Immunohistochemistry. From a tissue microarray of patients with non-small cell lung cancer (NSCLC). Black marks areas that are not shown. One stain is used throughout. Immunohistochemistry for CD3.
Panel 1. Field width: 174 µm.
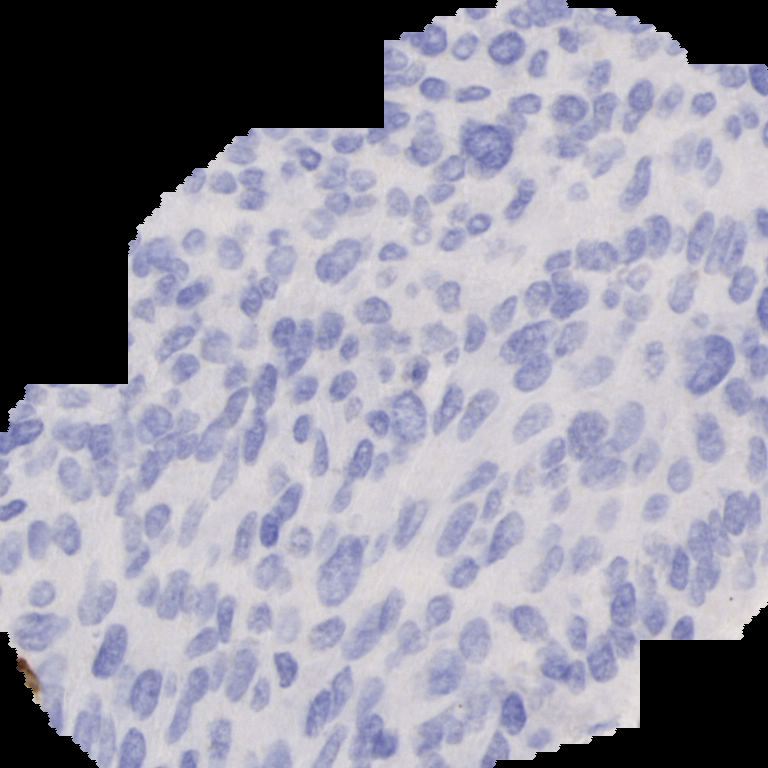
Tissue: tumor
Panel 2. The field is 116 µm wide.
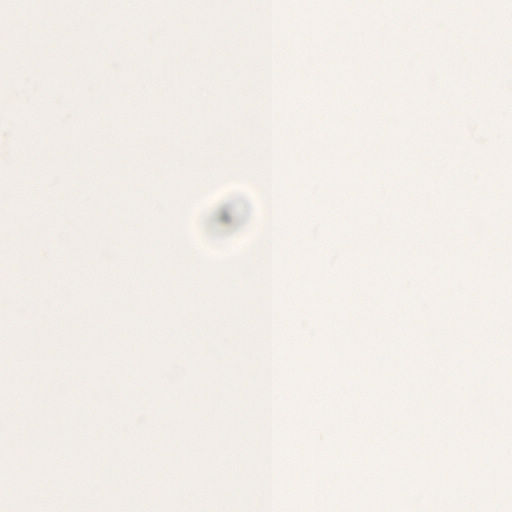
Tissue: background
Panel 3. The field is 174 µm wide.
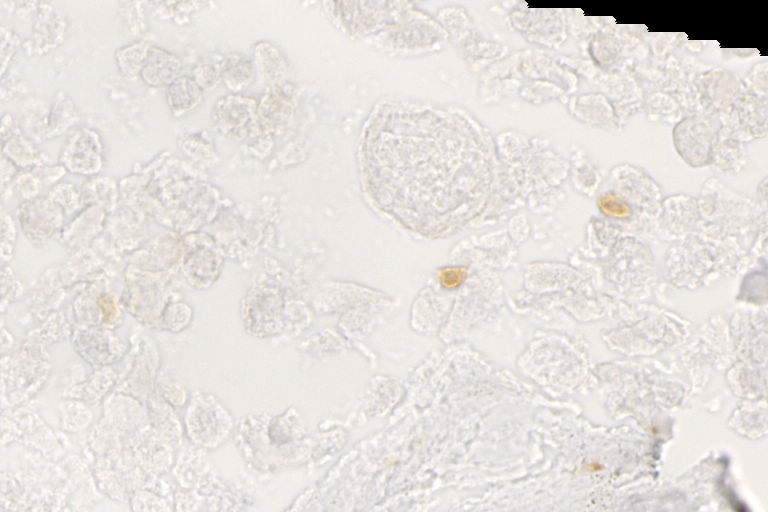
Tissue: necrosis